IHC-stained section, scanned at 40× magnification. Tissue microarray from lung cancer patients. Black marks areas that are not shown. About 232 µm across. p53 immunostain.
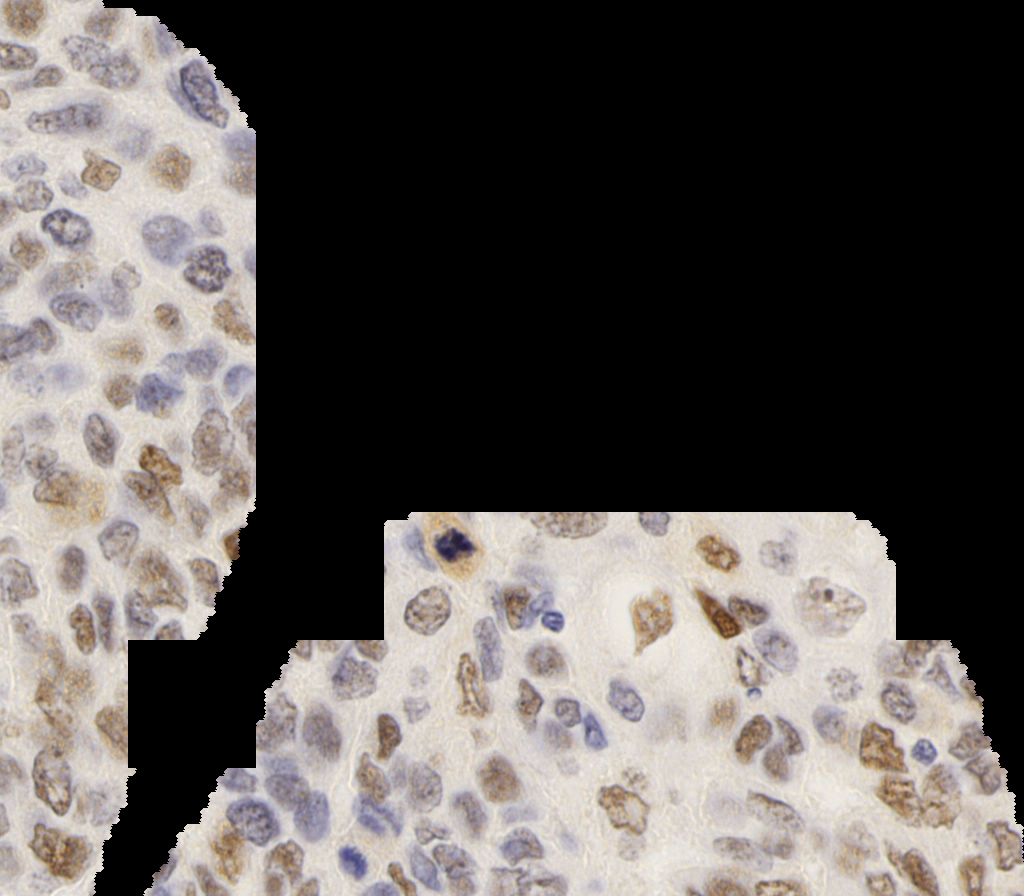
The region was marked as tumor cells.